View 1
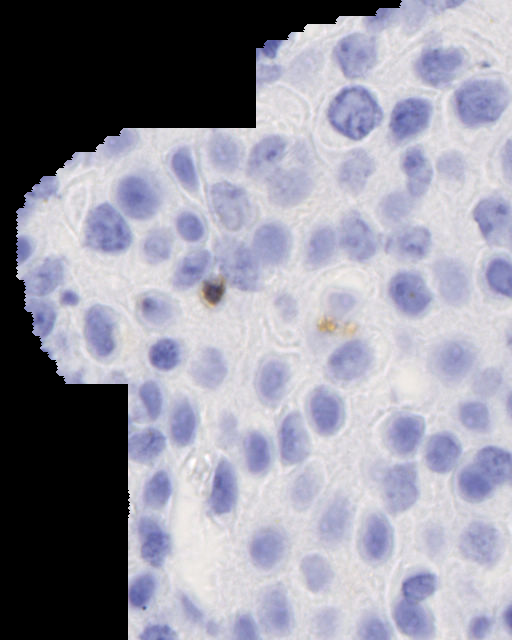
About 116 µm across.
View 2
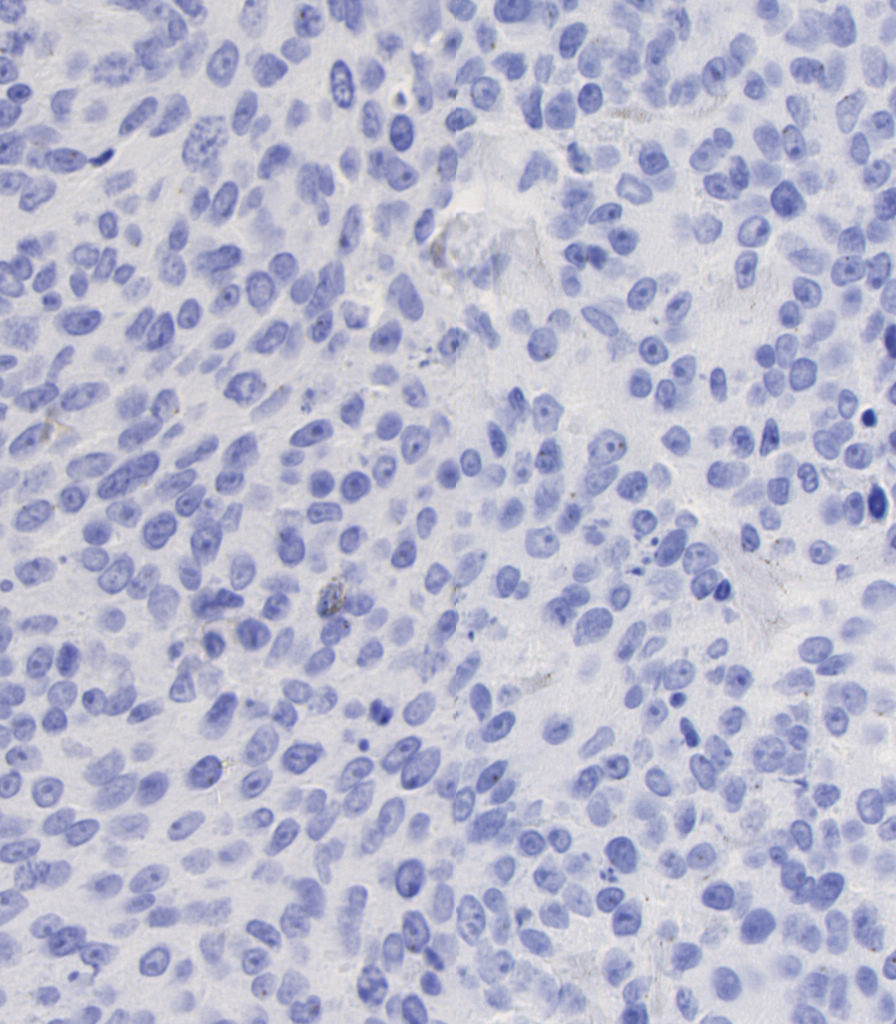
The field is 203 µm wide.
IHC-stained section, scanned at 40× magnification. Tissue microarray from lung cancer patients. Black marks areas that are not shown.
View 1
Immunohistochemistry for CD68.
Predominantly tumor tissue.
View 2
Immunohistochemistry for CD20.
This field shows tumor tissue.